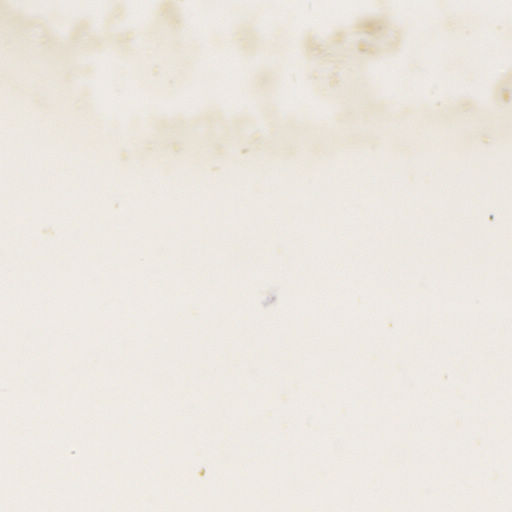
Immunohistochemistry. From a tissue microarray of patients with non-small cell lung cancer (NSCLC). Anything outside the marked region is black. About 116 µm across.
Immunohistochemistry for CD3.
Tissue type: background.